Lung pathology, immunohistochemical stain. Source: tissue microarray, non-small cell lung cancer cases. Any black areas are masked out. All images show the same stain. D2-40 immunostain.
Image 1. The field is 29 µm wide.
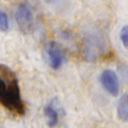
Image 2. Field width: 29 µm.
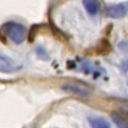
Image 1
{"tissue": "alveoli"}
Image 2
{"tissue": "alveoli"}